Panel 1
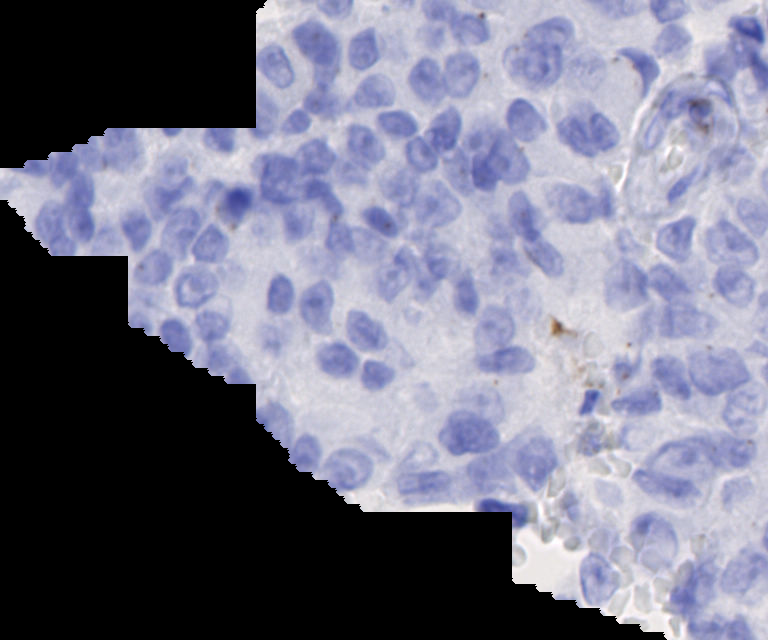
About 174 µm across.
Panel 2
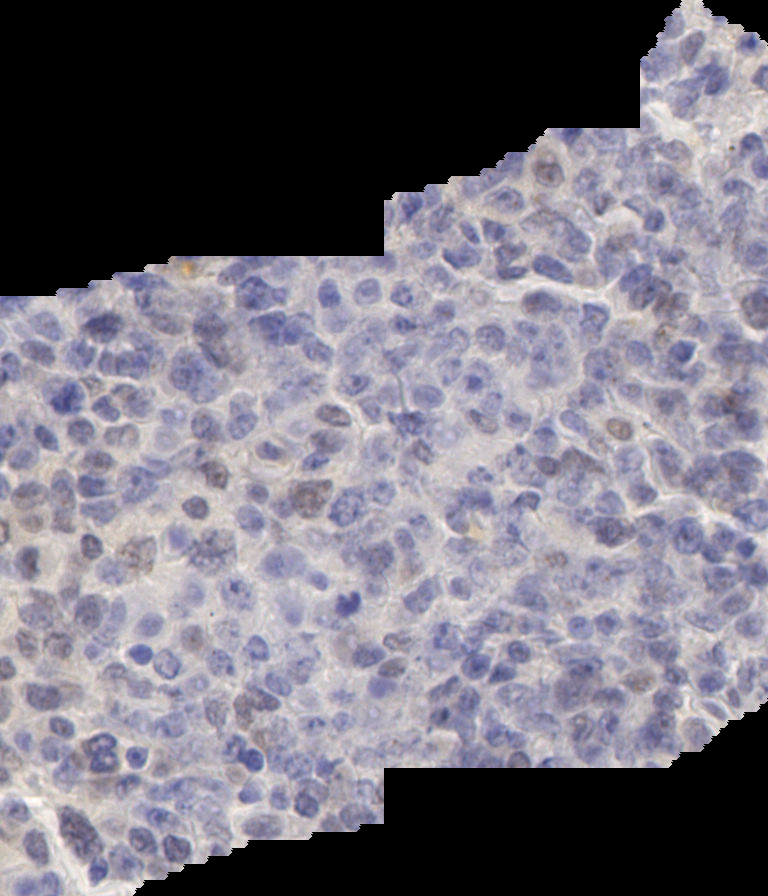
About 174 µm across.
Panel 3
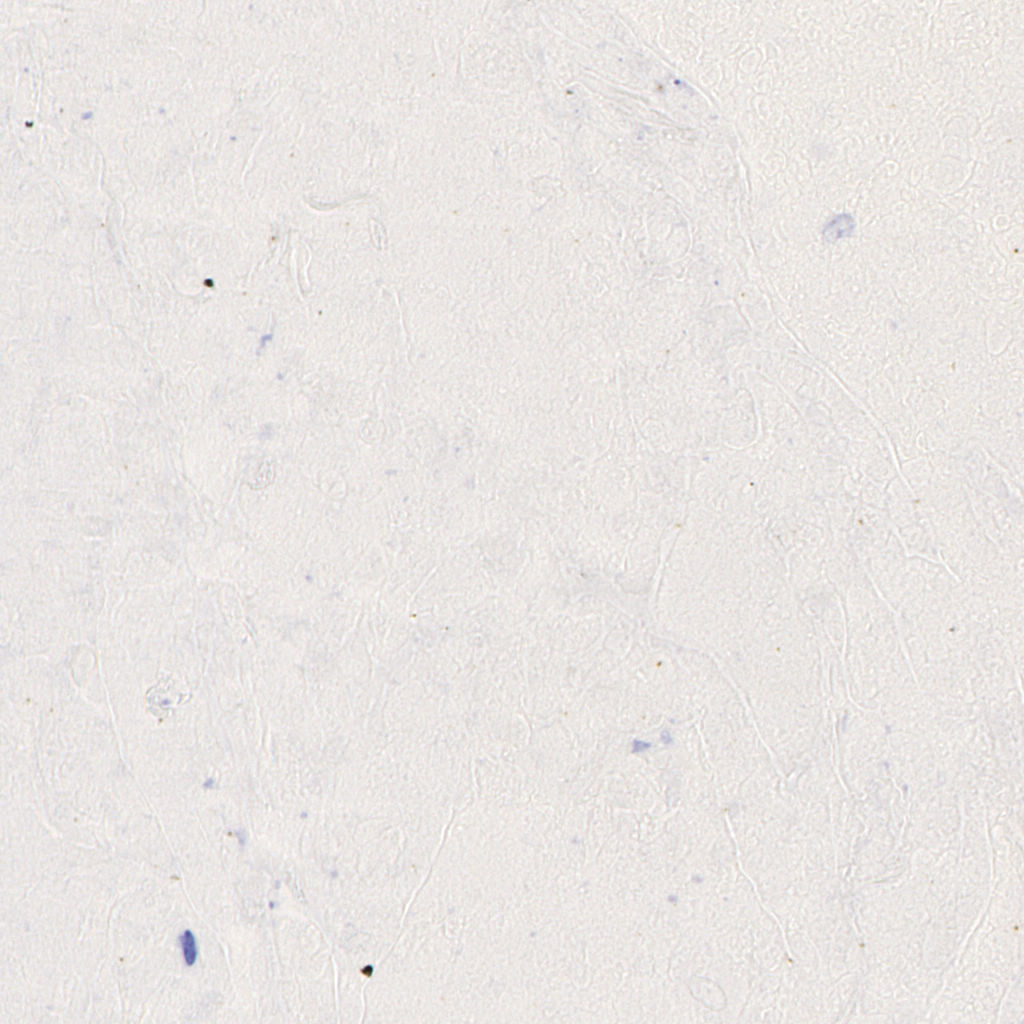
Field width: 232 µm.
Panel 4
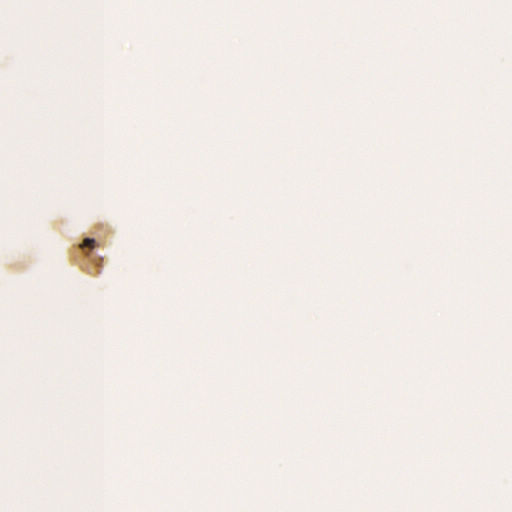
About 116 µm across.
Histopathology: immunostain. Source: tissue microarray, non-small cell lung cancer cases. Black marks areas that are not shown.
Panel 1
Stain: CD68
Tissue: tumor
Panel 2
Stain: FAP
Tissue: tumor
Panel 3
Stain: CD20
Tissue: necrosis
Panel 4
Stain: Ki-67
Tissue: background